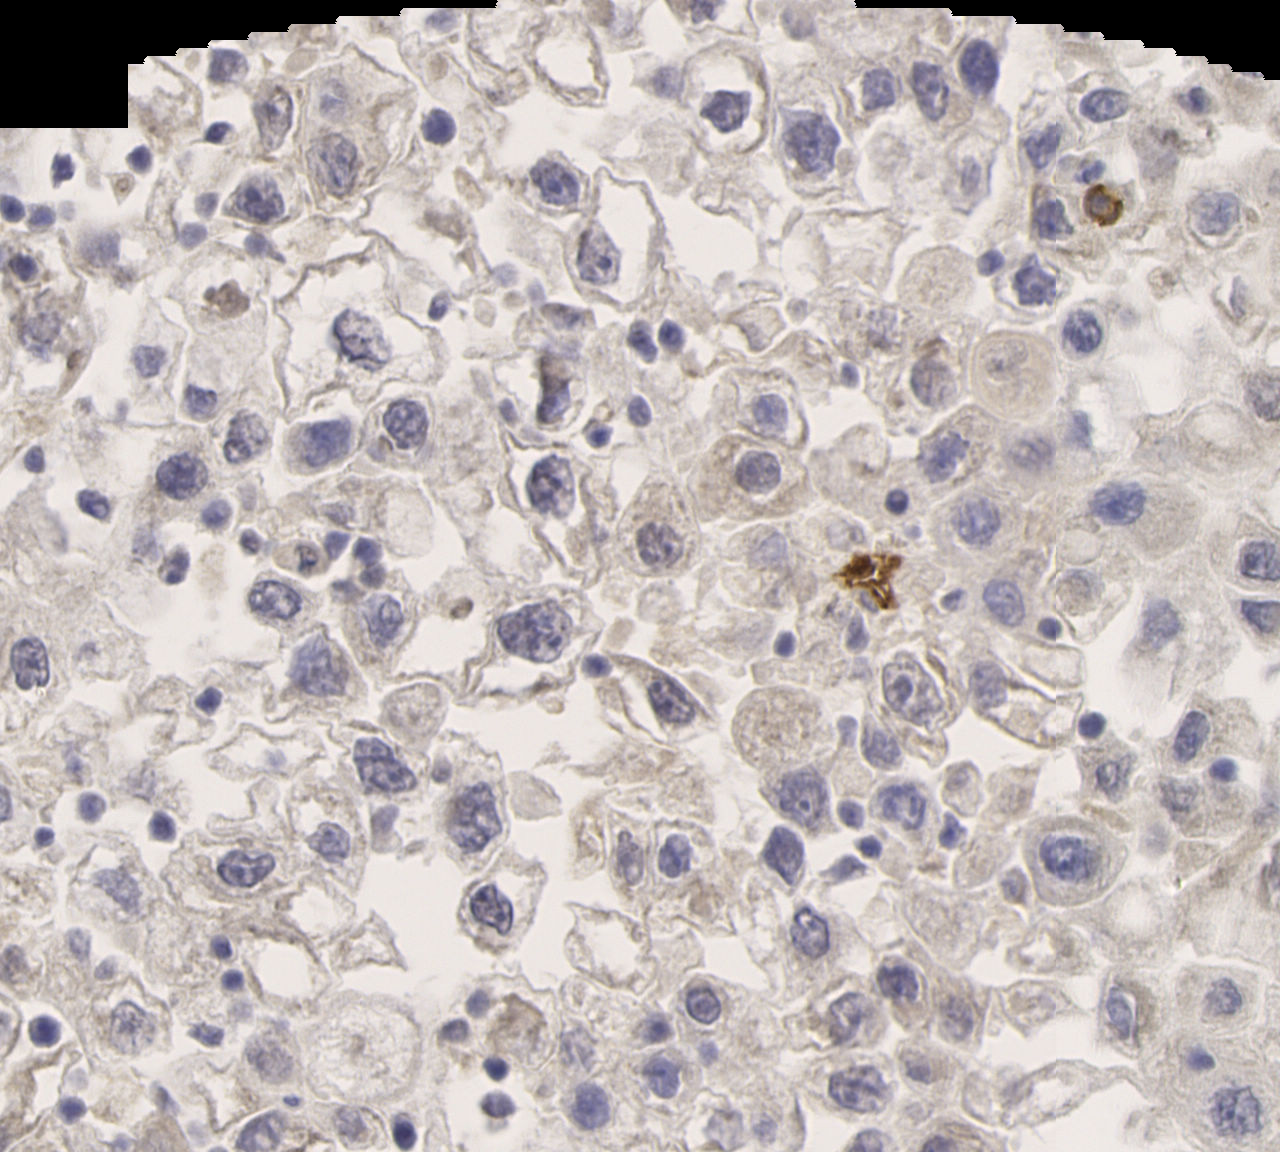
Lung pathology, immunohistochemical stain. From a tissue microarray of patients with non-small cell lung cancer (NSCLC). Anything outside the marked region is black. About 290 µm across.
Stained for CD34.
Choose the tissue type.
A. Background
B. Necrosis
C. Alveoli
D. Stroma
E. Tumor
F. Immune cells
E. Tumor